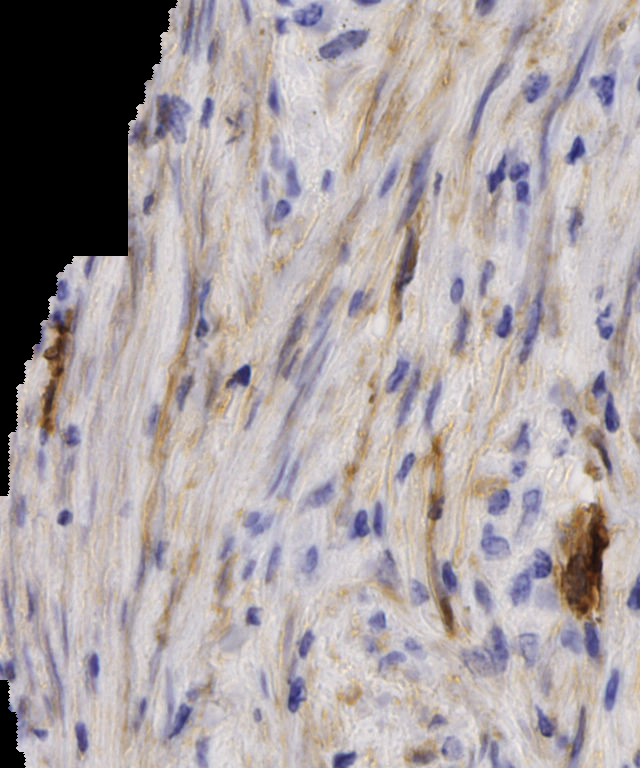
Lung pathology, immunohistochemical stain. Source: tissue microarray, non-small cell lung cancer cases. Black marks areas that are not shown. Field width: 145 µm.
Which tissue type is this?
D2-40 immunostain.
Stroma.